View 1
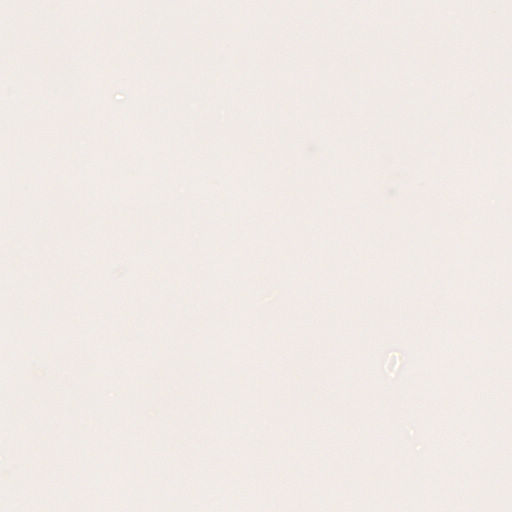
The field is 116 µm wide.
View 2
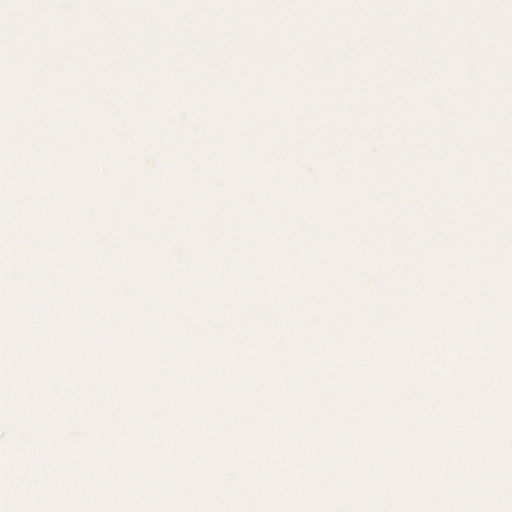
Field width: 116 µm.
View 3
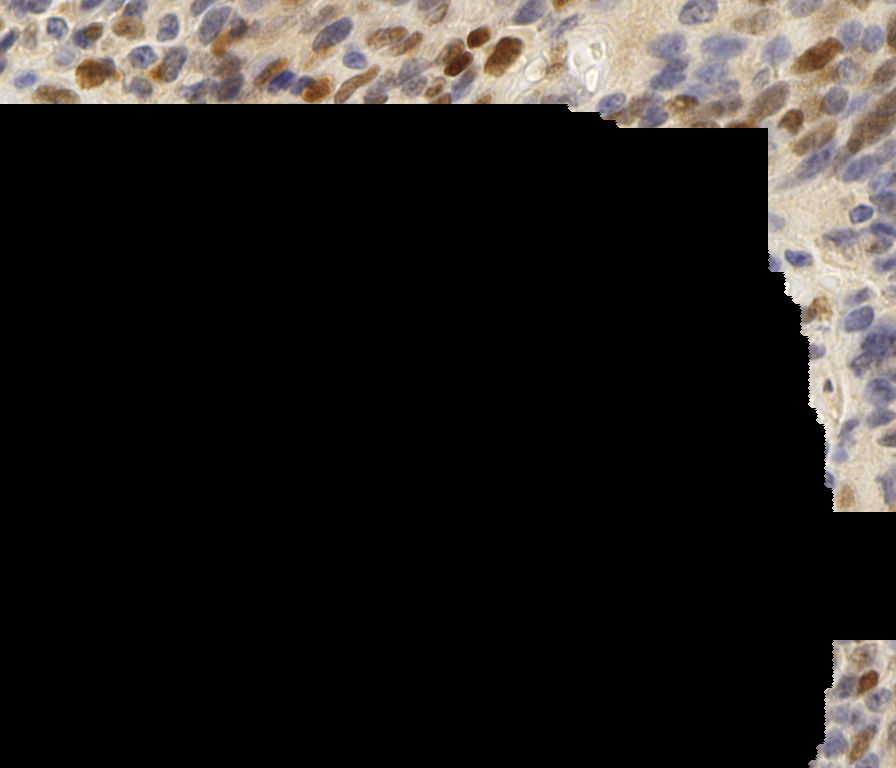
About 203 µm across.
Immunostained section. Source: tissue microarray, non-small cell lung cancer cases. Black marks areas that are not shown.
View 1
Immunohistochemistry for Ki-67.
Tissue type: background.
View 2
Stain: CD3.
Labeled "background".
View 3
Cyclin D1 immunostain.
Predominantly tumor cells.